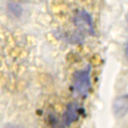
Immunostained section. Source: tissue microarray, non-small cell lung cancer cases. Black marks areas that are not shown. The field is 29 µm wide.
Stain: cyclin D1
Tissue: alveoli